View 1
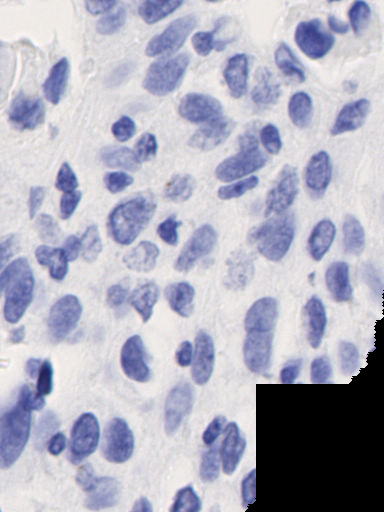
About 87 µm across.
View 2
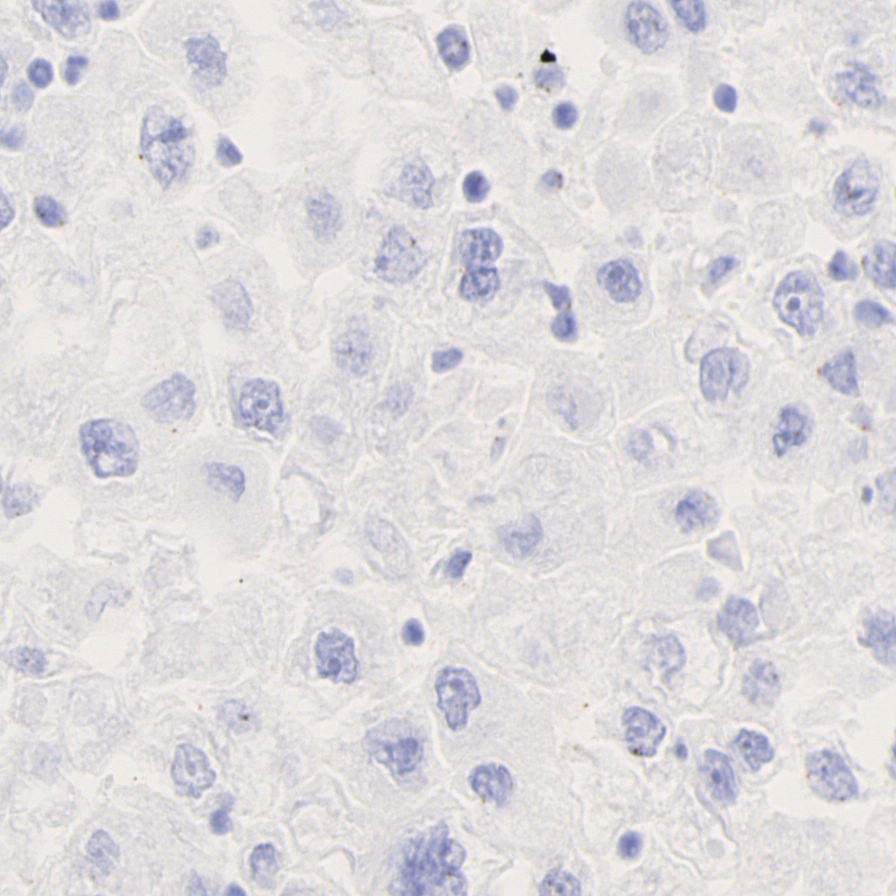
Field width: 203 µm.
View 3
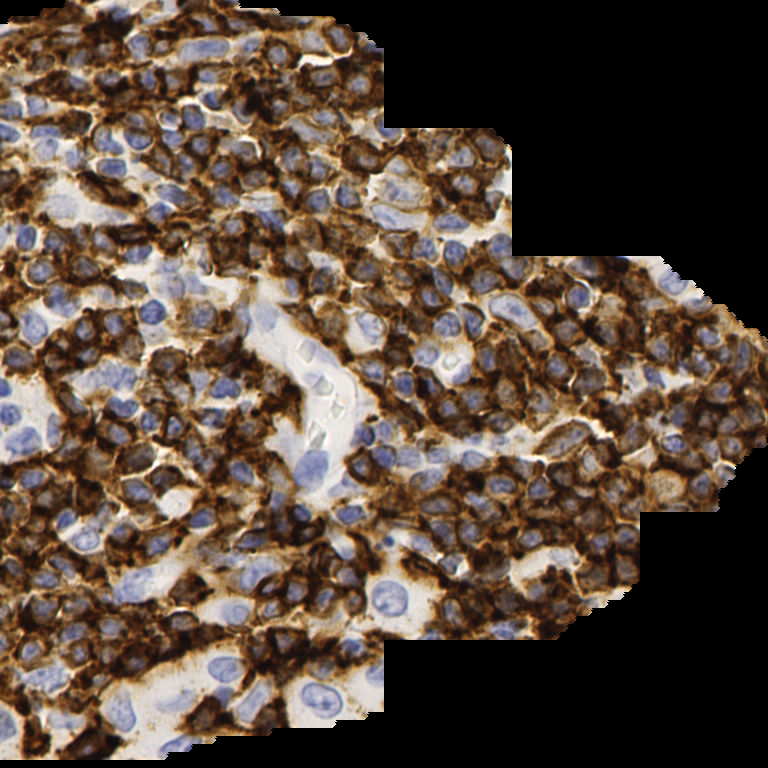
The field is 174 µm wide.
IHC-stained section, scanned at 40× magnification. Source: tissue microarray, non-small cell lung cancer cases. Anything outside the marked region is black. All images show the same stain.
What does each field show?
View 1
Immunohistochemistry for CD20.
Tumor cells.
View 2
Tumor cells.
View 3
Immune cells.